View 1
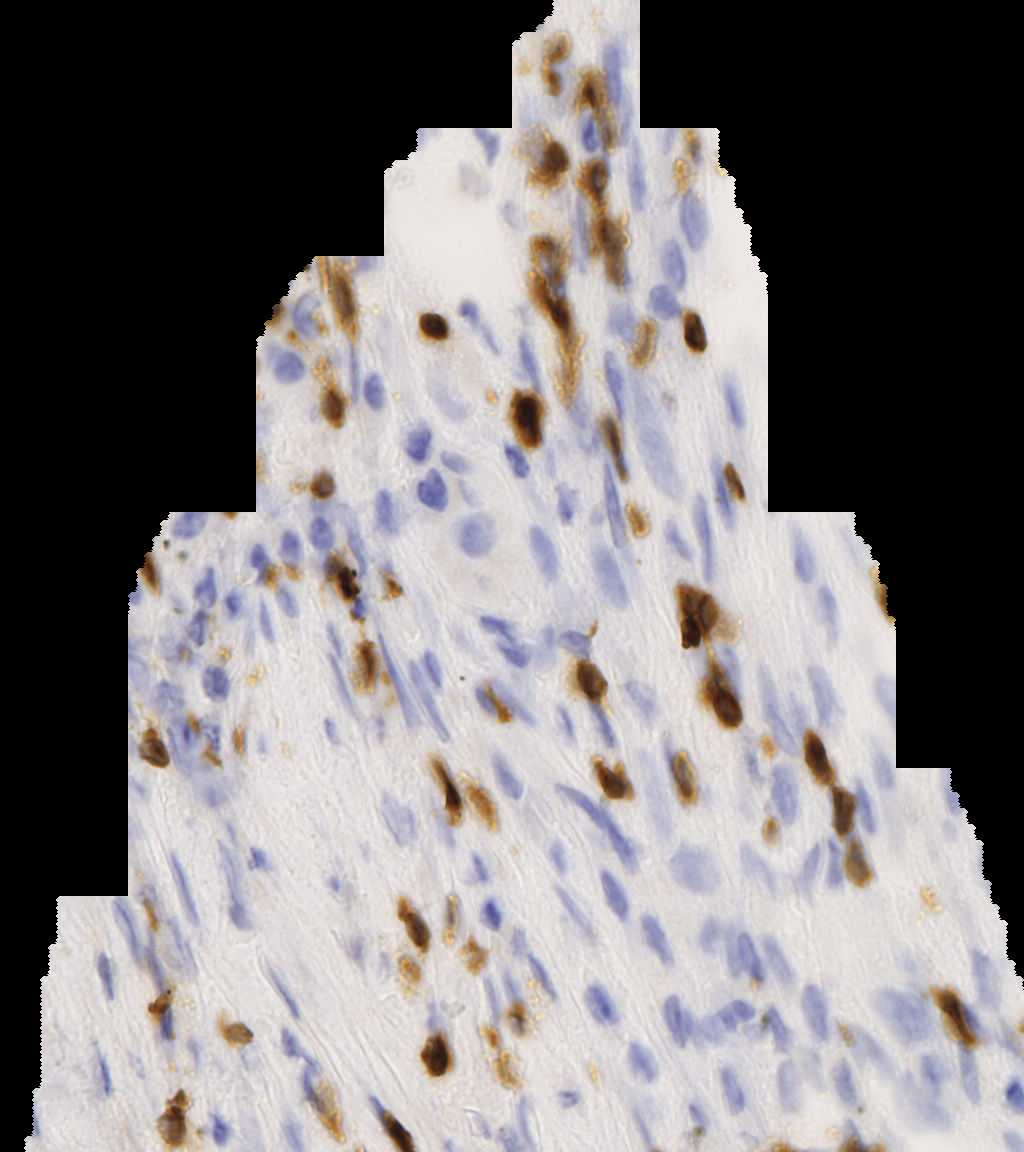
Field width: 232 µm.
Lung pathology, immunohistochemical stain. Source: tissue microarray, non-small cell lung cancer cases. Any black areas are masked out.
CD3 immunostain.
Tissue type: stroma.
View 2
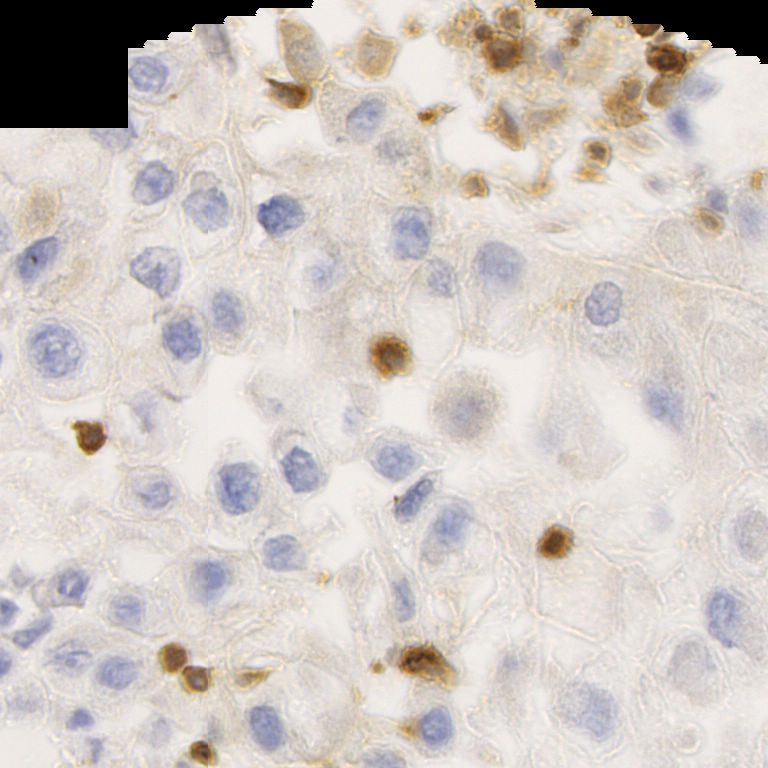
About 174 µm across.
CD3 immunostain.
This field shows tumor.